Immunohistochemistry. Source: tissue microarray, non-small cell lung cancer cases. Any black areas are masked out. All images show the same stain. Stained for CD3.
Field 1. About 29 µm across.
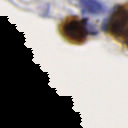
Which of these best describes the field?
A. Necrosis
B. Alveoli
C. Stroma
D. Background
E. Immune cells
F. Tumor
B. Alveoli
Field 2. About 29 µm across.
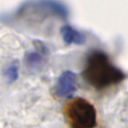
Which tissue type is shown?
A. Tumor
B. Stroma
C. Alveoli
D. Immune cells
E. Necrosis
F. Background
C. Alveoli